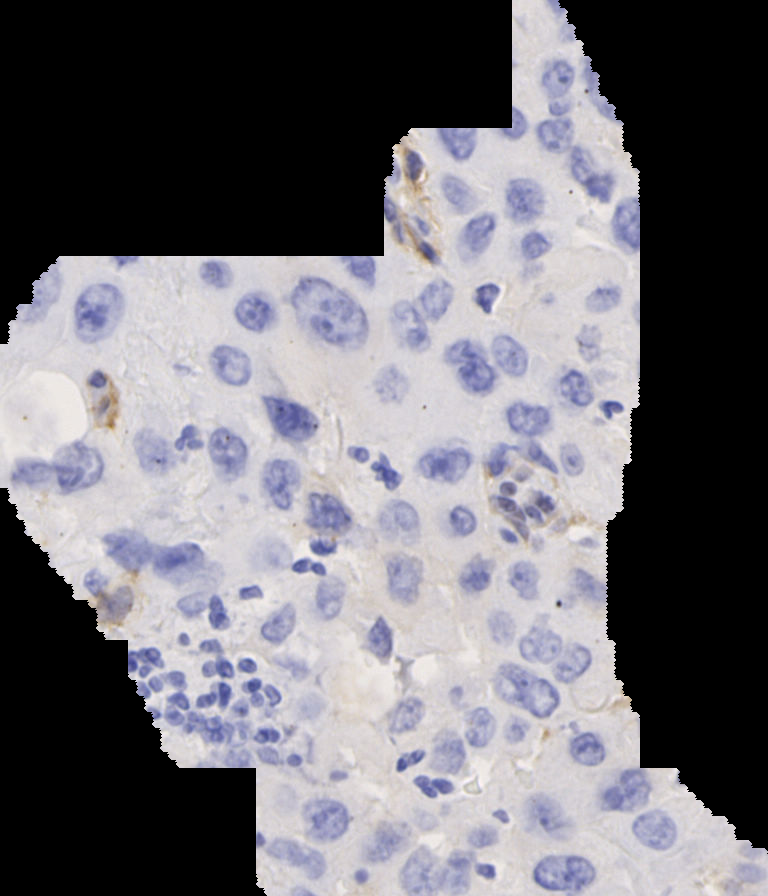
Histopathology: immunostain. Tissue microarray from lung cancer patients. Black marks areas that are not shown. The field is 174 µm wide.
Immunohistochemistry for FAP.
This field shows tumor cells.